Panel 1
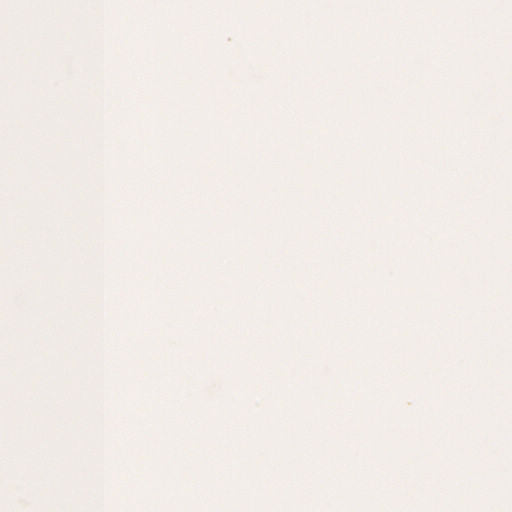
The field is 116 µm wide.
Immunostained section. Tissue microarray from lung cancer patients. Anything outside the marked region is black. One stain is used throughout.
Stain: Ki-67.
Tissue type: background.
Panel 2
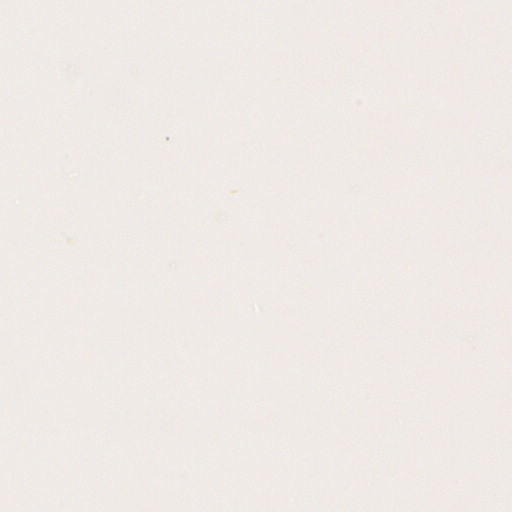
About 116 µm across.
Tissue type: background.
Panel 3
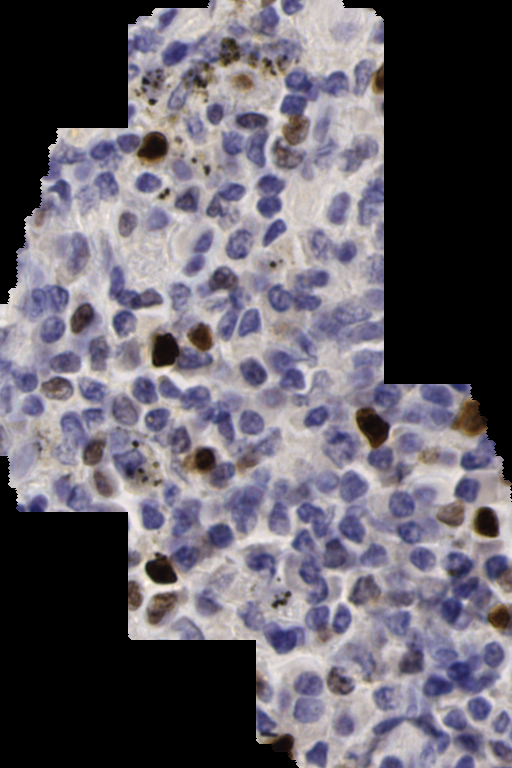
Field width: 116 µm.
The field consists mainly of immune cells.